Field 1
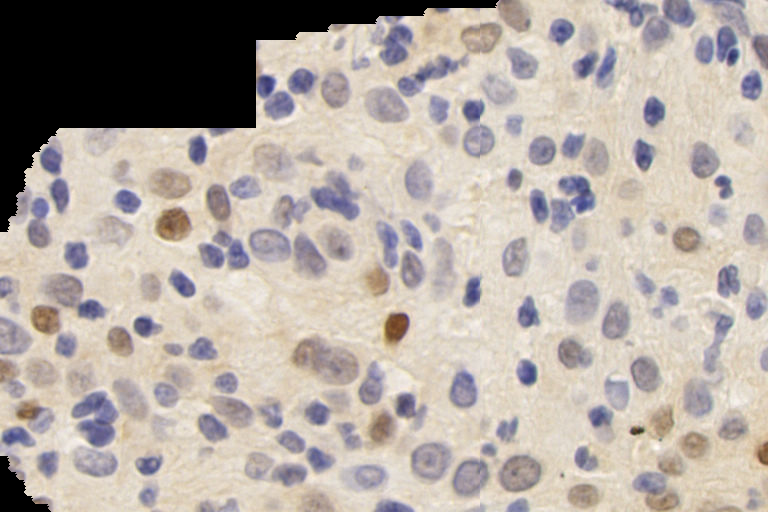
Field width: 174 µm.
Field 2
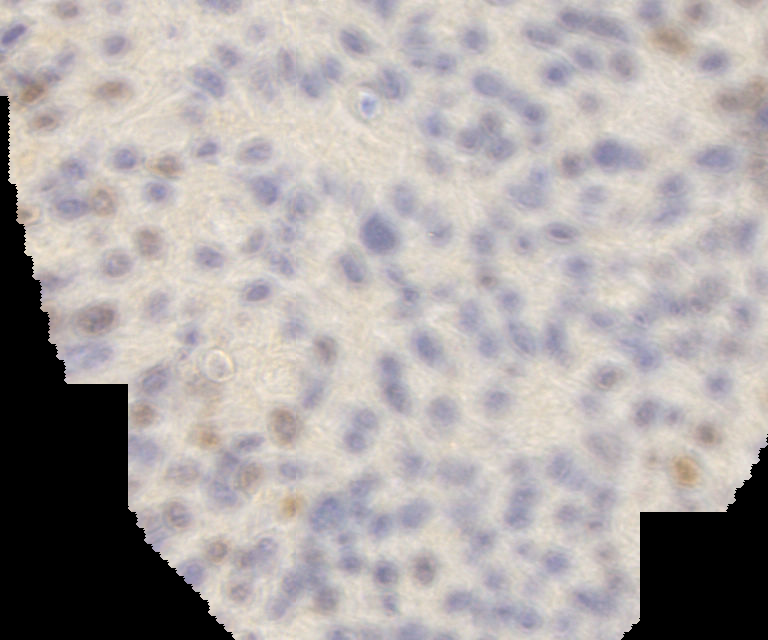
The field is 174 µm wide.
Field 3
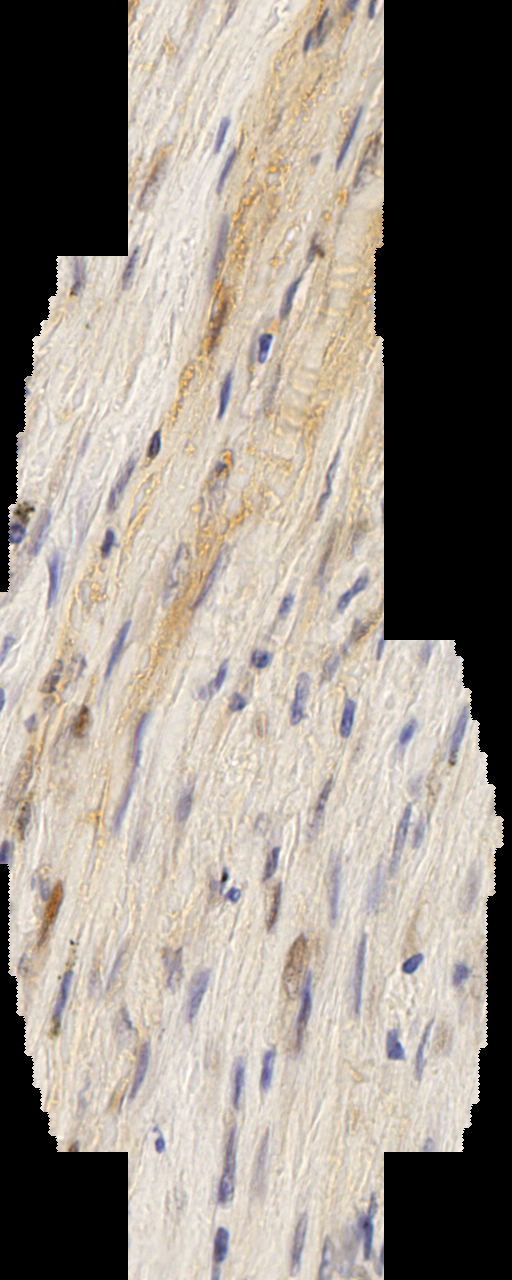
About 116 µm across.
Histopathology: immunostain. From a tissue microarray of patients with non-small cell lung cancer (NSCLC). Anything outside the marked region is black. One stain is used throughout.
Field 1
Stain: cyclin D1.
Predominantly tumor.
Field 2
The field consists mainly of tumor.
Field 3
This field shows stroma.